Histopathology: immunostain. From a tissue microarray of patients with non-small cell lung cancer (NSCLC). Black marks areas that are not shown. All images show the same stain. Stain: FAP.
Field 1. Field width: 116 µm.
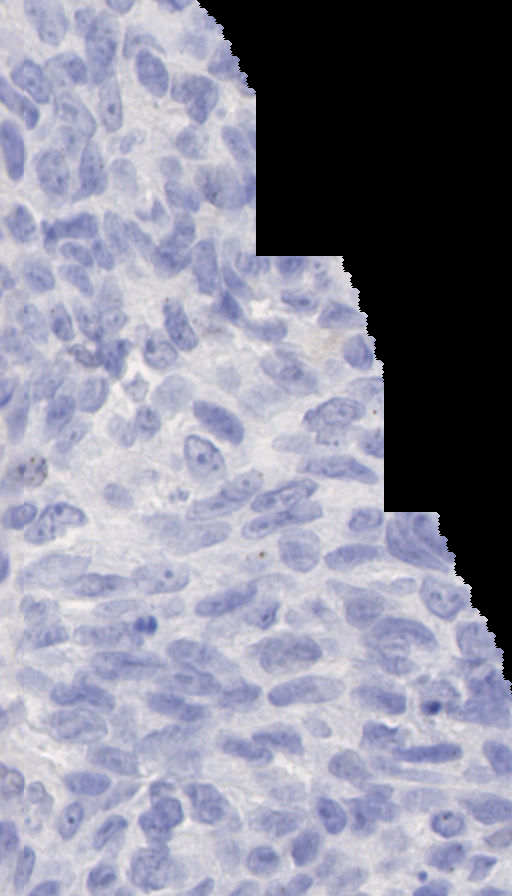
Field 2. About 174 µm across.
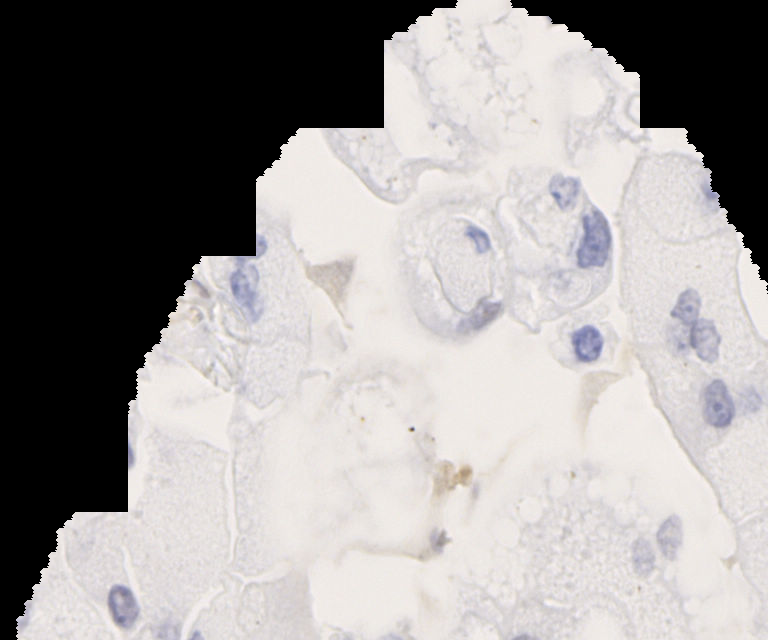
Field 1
Tissue: tumor
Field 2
Tissue: tumor